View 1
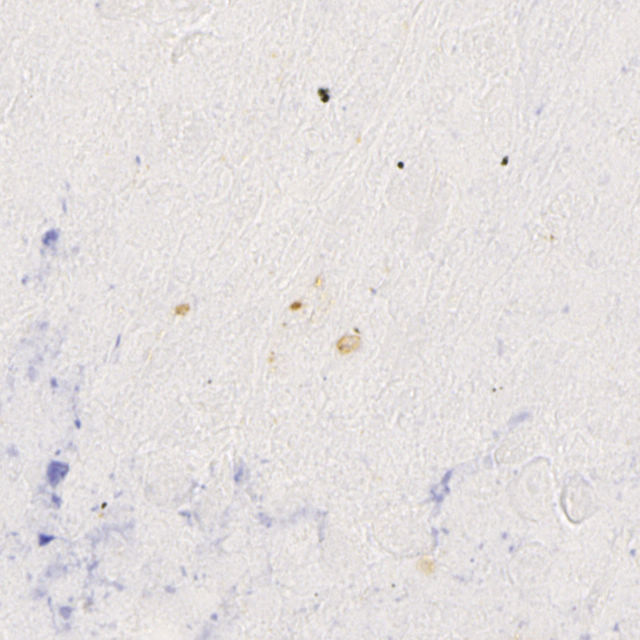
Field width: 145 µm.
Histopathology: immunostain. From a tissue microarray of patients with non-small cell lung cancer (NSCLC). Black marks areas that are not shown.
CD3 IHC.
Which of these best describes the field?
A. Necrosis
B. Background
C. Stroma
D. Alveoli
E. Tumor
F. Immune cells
A. Necrosis
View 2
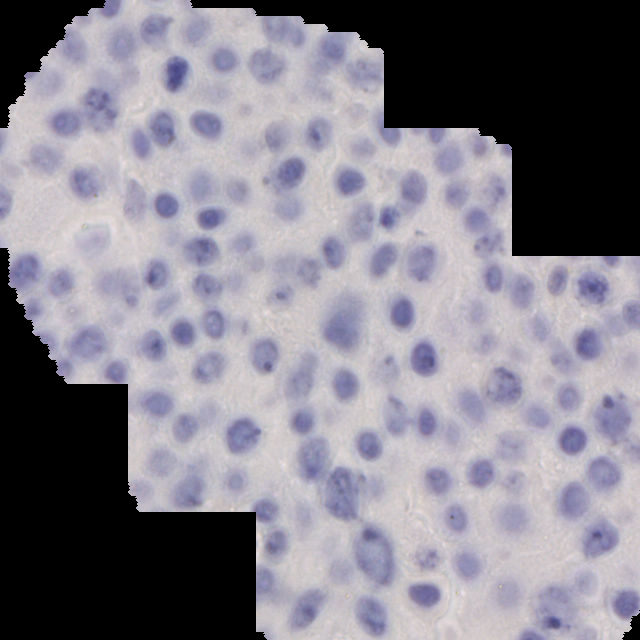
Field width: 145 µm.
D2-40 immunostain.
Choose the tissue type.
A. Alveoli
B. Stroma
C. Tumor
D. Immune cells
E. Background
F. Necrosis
C. Tumor